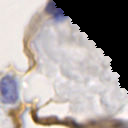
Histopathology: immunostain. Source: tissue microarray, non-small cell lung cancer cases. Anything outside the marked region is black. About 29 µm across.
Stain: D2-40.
This field shows alveoli.